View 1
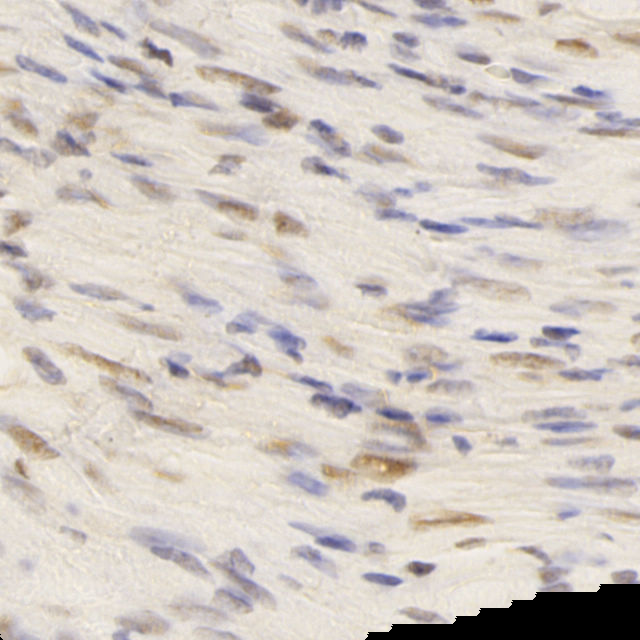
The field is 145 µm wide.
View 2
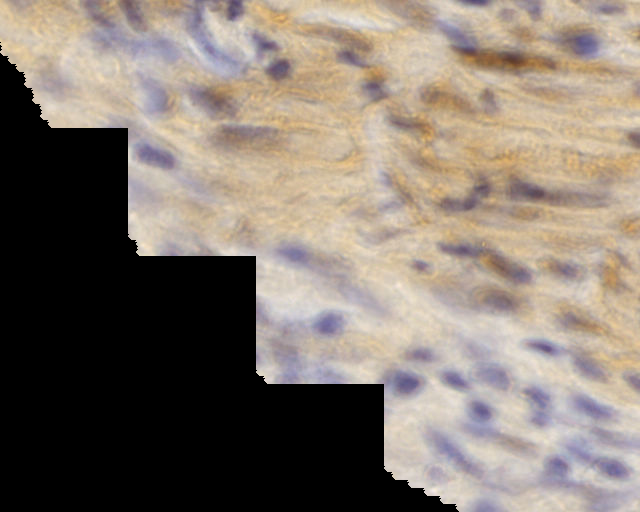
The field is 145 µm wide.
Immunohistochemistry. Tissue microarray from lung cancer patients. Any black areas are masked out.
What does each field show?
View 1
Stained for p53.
Stroma.
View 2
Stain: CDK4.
Stroma.